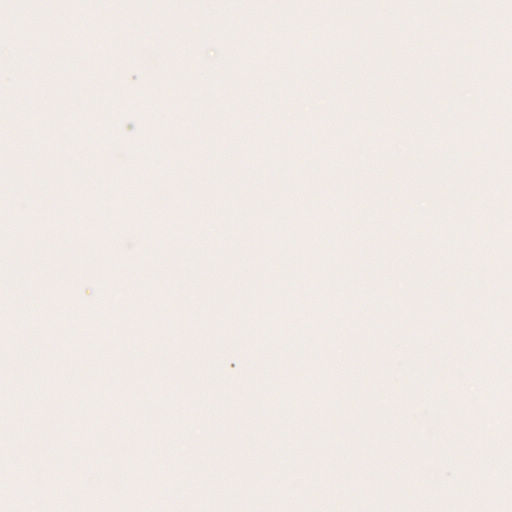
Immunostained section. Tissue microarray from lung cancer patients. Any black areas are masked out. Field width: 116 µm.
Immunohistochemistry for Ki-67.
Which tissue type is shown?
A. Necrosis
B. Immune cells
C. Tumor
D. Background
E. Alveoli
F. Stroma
D. Background